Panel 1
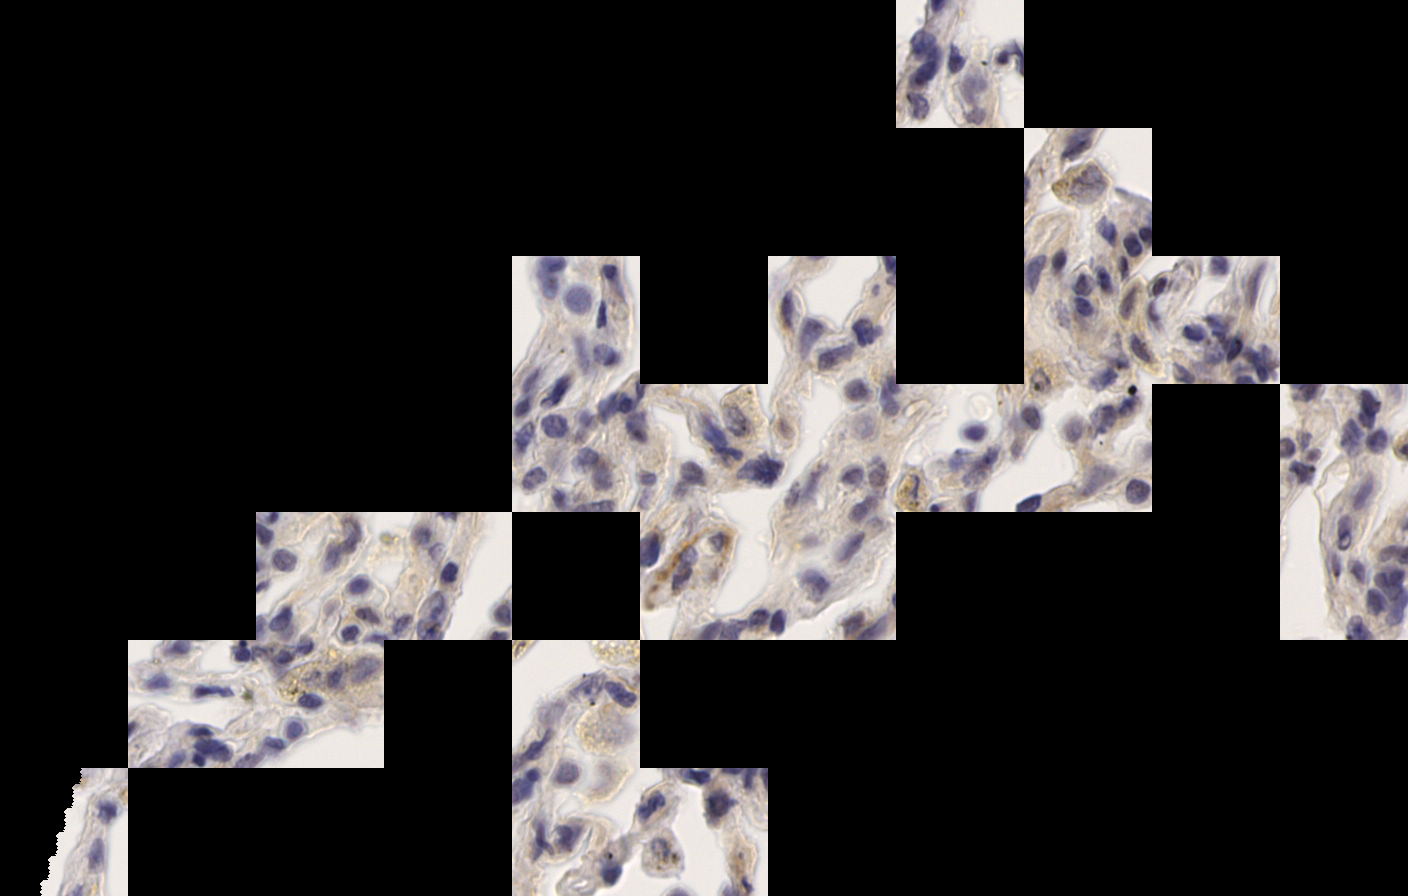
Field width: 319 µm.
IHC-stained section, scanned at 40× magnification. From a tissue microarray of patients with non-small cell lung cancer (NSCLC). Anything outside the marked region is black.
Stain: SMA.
This field shows alveolar tissue.
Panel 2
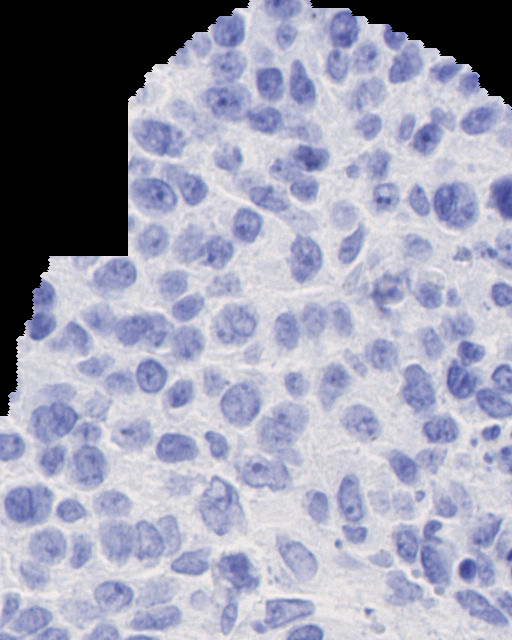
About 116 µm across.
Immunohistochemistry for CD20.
Tissue type: tumor tissue.
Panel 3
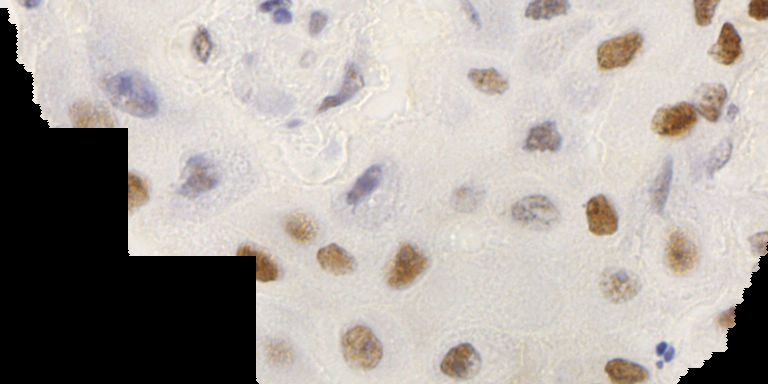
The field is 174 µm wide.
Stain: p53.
This field shows tumor tissue.
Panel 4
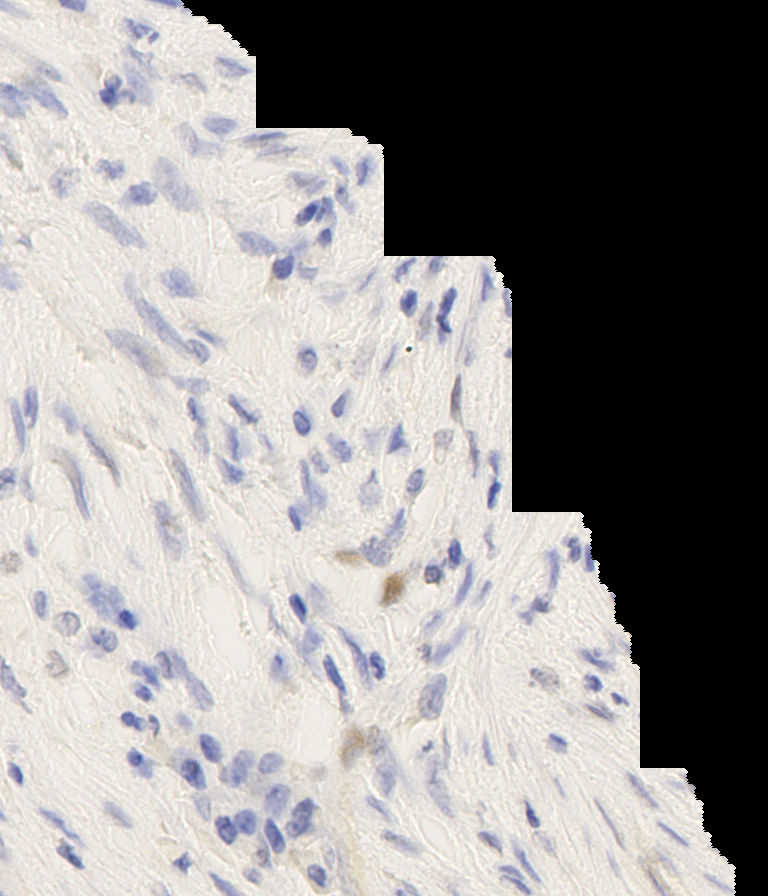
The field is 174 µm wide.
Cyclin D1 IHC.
This field shows stroma.